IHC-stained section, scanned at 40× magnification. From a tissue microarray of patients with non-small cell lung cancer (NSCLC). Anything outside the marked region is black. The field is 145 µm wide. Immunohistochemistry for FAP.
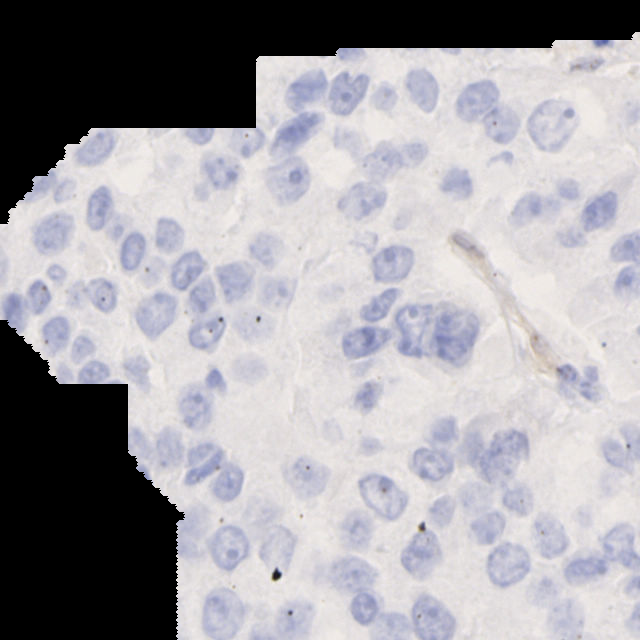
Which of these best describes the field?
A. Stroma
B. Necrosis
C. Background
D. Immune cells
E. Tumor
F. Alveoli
E. Tumor